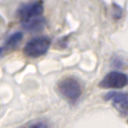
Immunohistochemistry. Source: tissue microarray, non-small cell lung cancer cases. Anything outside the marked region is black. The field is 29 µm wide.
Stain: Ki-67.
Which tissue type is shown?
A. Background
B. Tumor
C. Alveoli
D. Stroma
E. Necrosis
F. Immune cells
C. Alveoli